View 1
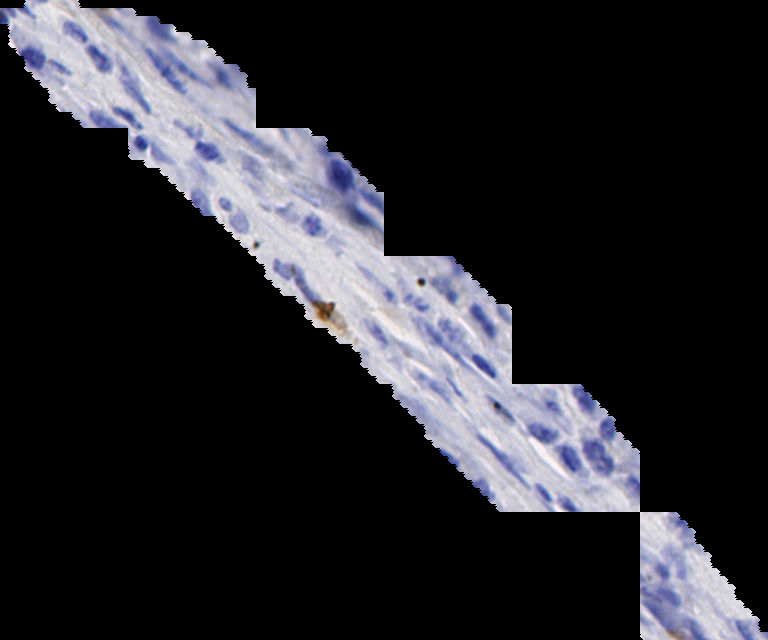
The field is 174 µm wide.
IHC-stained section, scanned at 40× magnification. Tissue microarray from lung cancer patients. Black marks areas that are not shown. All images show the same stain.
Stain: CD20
Tissue: stroma
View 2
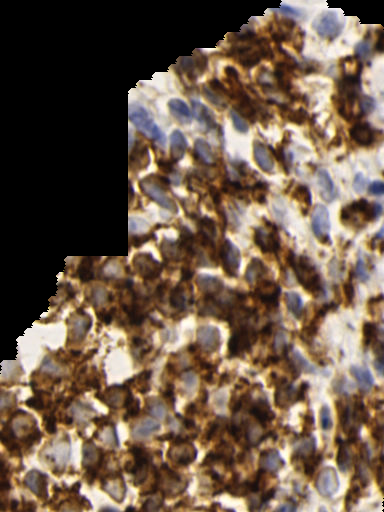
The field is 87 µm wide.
Tissue: immune cells
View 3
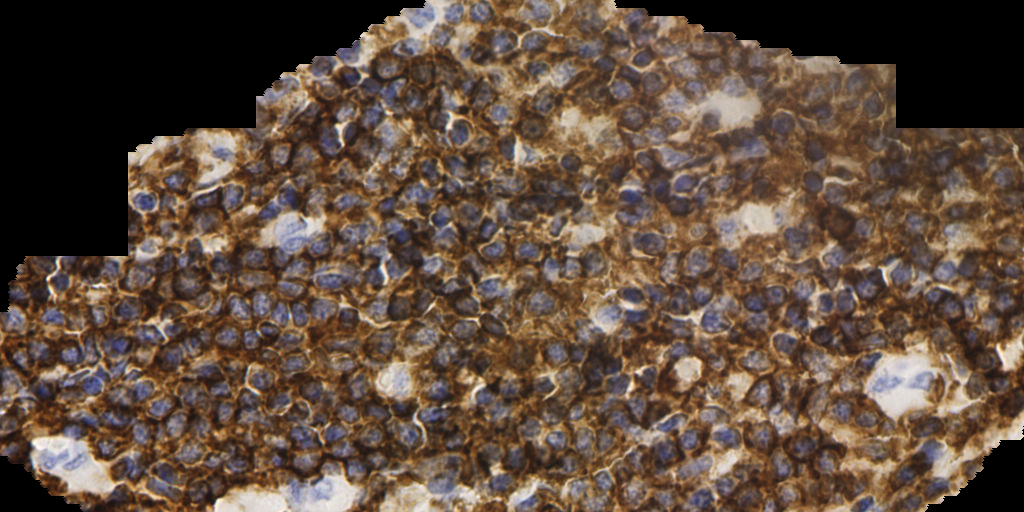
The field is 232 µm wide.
Tissue: immune cells
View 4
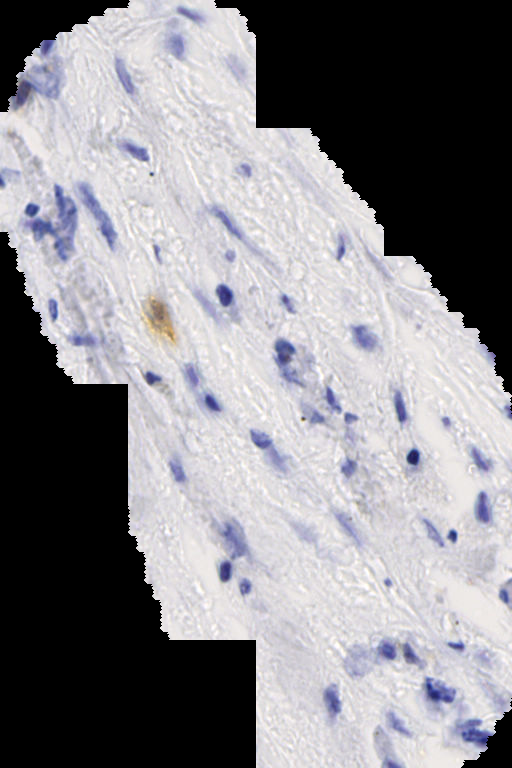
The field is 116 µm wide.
Tissue: stroma